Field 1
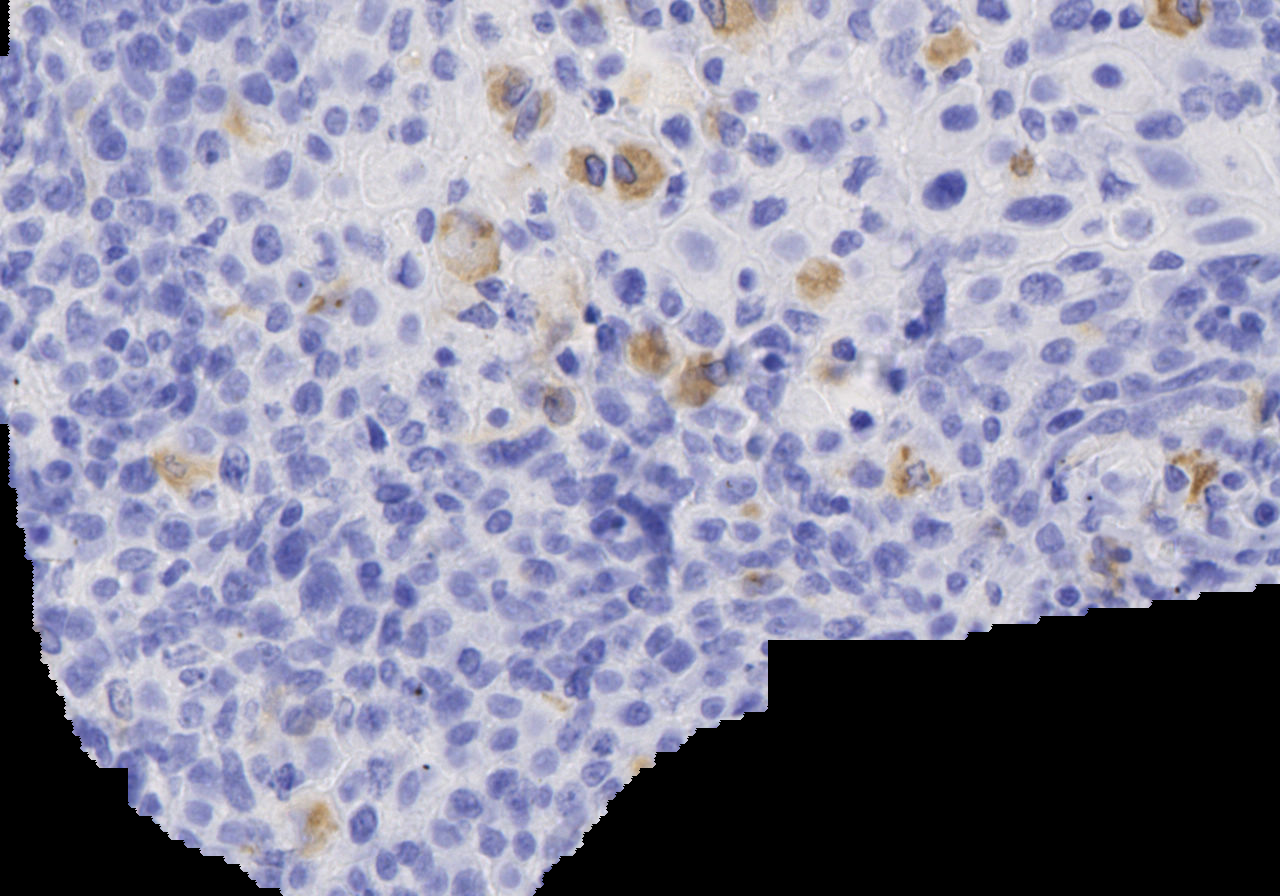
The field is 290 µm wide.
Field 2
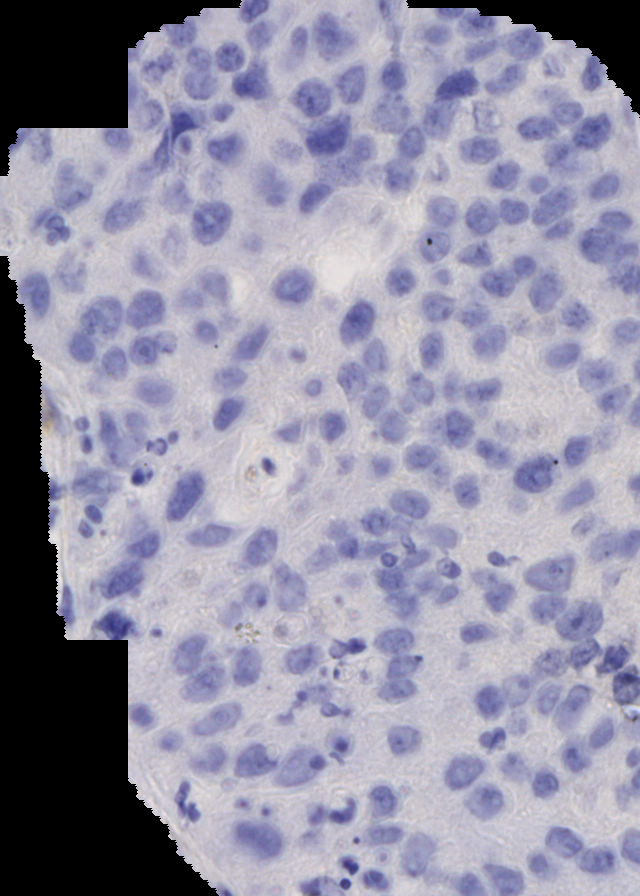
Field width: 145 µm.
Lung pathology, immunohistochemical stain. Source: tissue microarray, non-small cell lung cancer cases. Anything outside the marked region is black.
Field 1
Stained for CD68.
The field consists mainly of tumor.
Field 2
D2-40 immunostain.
Tumor.